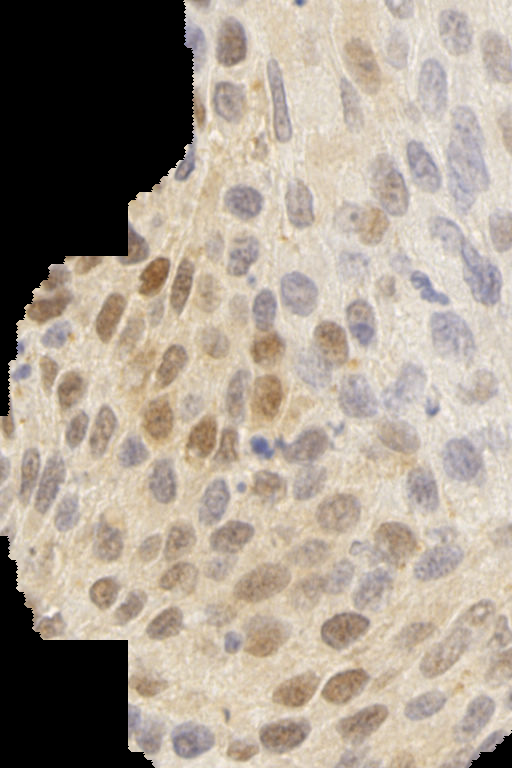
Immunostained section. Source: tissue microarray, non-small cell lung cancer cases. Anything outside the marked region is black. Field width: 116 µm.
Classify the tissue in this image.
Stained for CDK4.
Tumor cells.